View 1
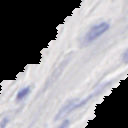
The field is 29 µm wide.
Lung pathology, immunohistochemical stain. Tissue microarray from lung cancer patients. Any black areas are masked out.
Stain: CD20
Tissue: stroma
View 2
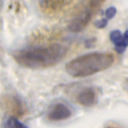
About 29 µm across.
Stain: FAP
Tissue: alveoli
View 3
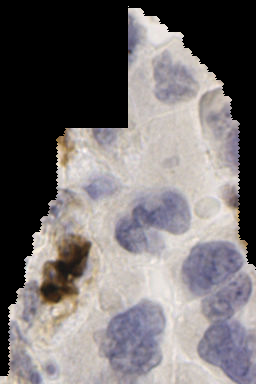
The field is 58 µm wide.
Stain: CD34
Tissue: tumor